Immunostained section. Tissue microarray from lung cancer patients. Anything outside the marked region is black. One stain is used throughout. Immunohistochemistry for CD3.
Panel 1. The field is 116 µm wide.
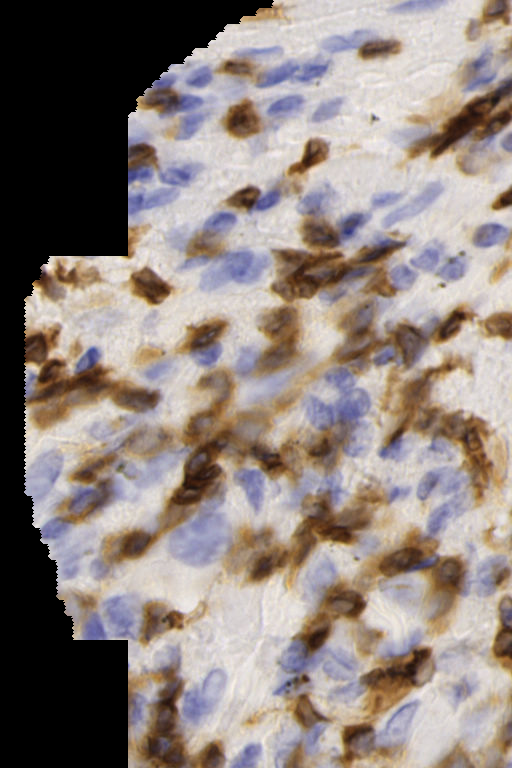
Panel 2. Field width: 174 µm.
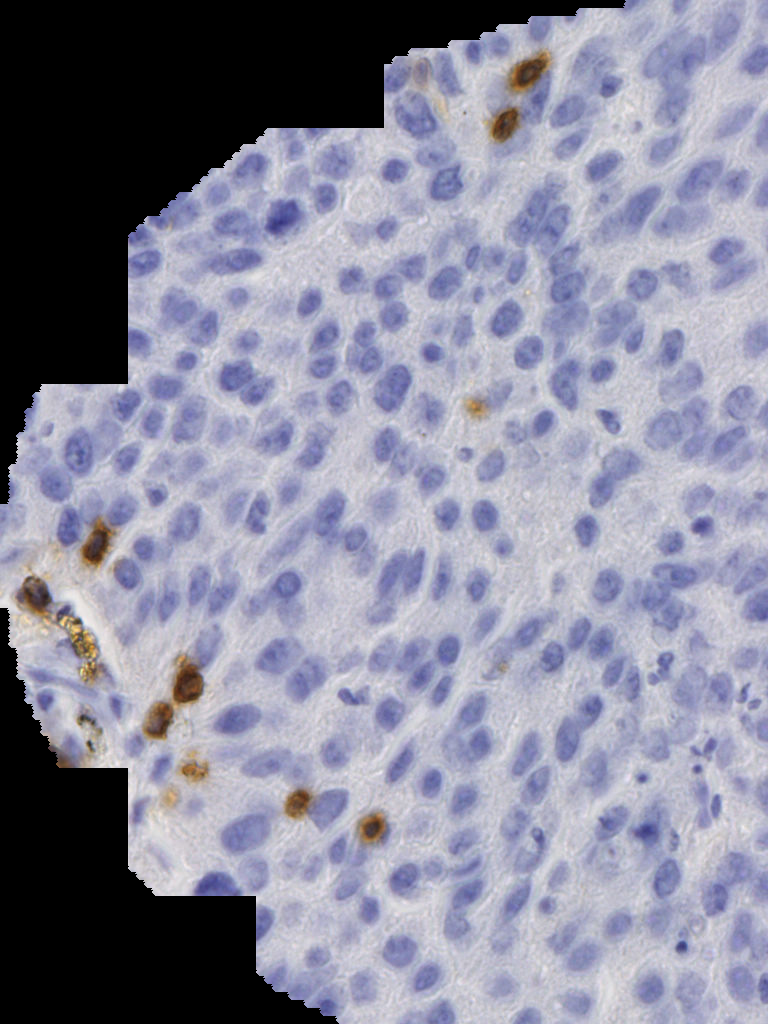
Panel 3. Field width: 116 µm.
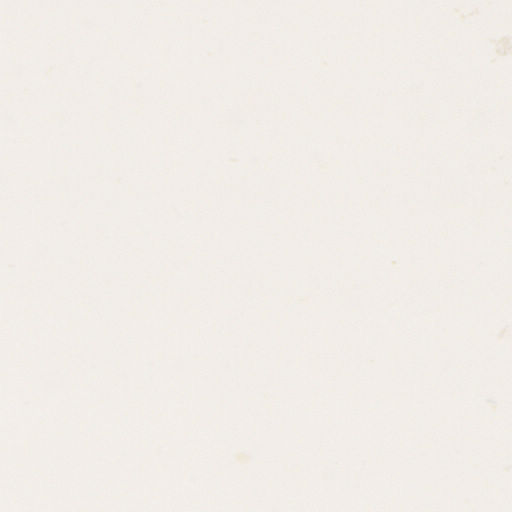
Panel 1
Predominantly immune cells.
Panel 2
Predominantly tumor cells.
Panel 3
Tissue type: background.